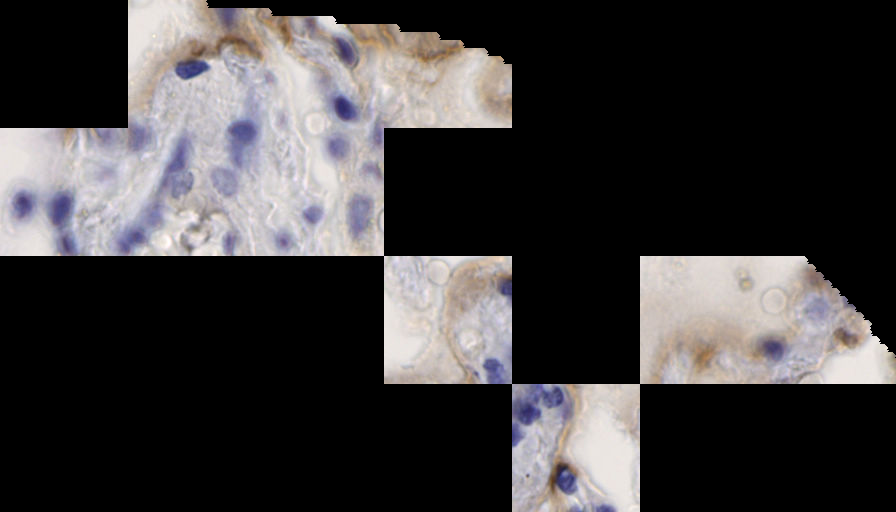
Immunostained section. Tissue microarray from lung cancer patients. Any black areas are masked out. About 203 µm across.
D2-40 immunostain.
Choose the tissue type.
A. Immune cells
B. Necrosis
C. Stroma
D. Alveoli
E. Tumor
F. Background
D. Alveoli